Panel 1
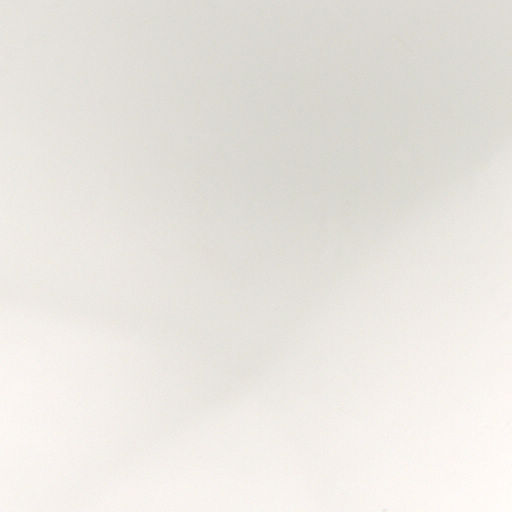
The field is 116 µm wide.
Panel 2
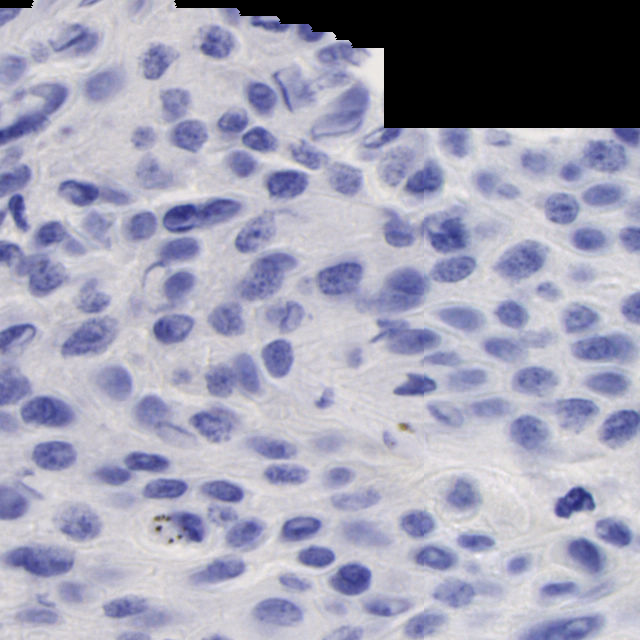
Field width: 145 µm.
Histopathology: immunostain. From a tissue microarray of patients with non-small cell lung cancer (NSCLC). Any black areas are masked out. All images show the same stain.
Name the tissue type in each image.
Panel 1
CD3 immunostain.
Background.
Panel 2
Tumor tissue.